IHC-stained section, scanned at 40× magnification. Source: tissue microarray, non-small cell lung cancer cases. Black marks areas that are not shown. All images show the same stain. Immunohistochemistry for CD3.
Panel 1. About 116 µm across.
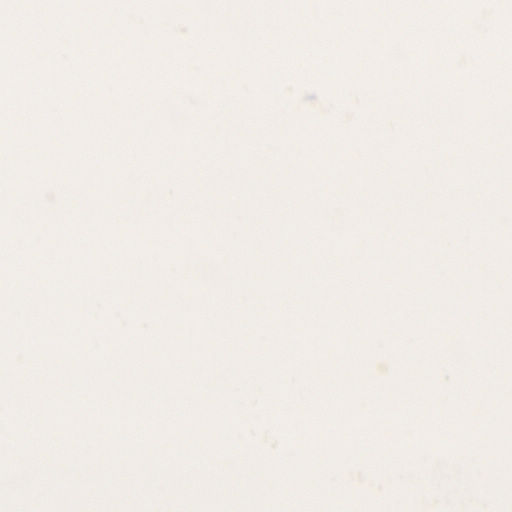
Tissue: background
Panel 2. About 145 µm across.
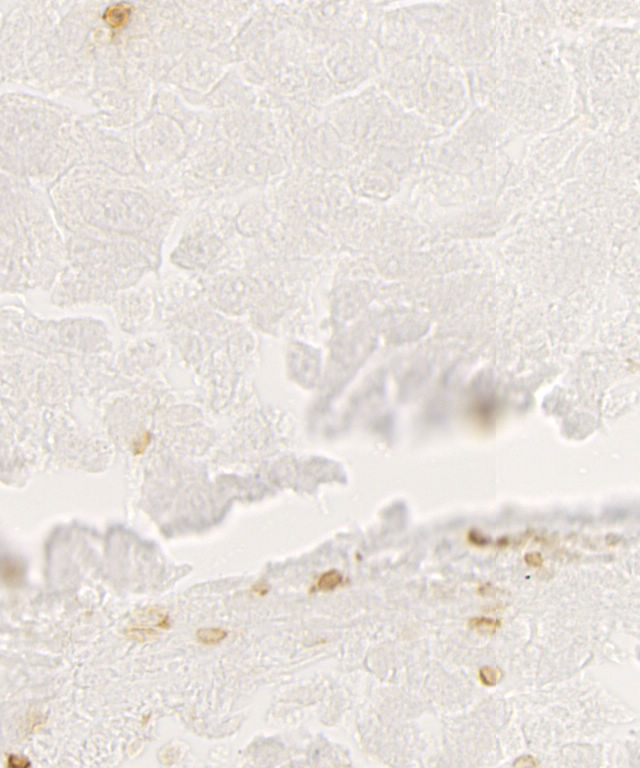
Tissue: necrosis